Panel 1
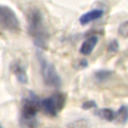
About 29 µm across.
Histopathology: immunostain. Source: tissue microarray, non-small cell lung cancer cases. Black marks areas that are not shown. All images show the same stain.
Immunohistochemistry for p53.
This field shows alveoli.
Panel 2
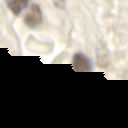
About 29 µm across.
This field shows alveoli.